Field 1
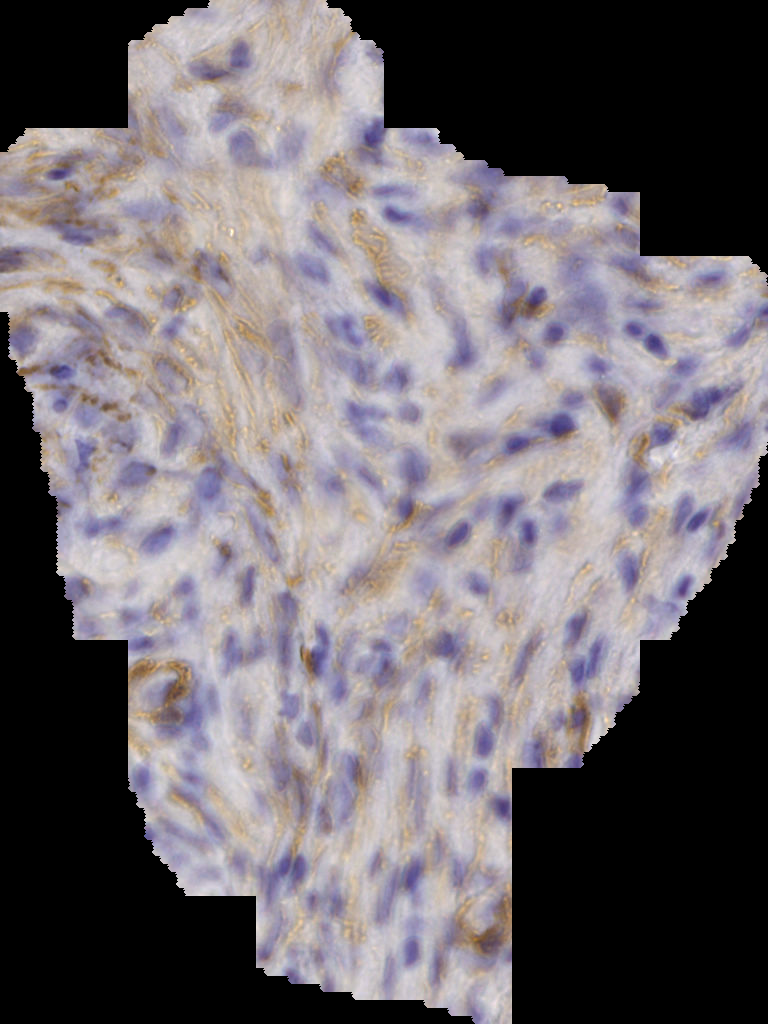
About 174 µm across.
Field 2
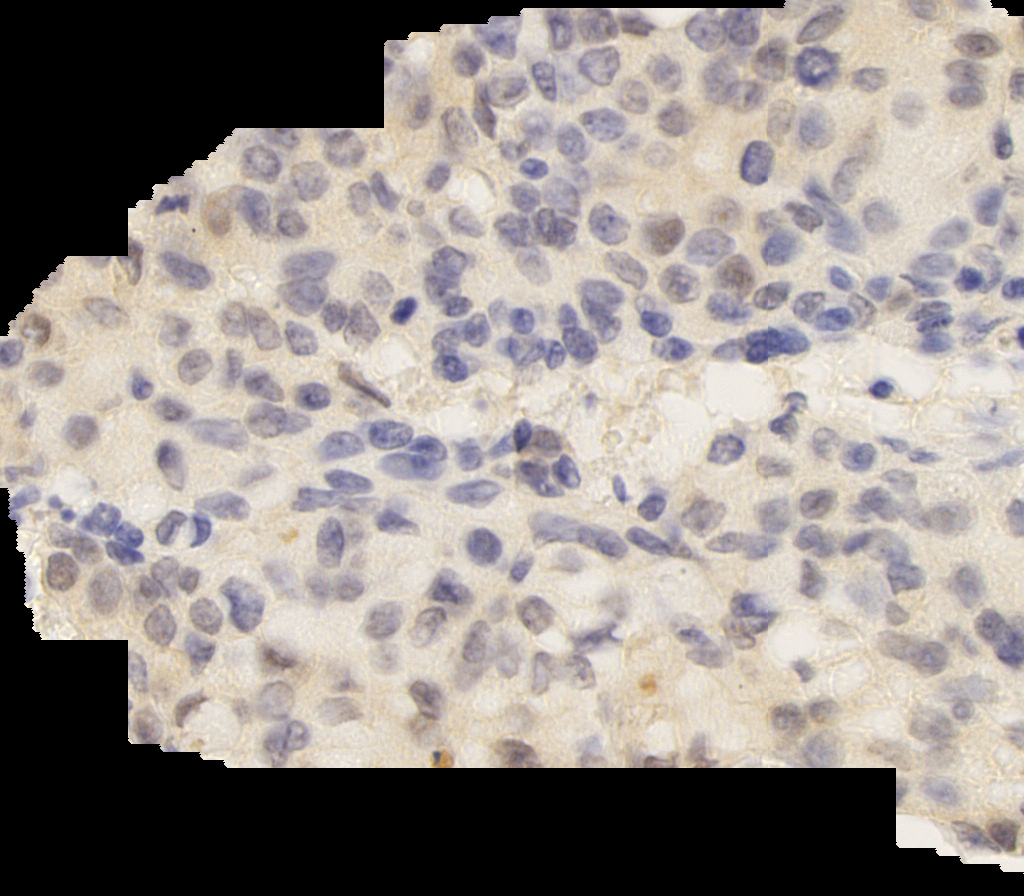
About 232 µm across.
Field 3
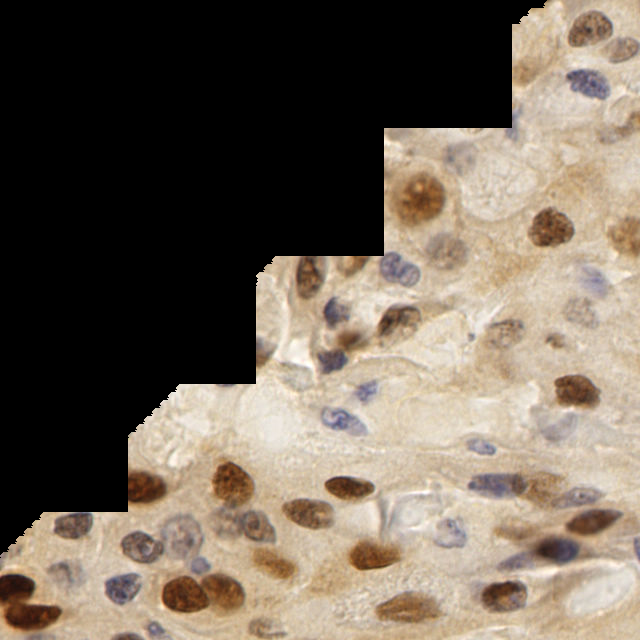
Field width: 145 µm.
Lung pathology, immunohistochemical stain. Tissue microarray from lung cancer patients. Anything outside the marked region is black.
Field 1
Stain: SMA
Tissue: stroma
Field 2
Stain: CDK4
Tissue: tumor
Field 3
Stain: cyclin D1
Tissue: tumor